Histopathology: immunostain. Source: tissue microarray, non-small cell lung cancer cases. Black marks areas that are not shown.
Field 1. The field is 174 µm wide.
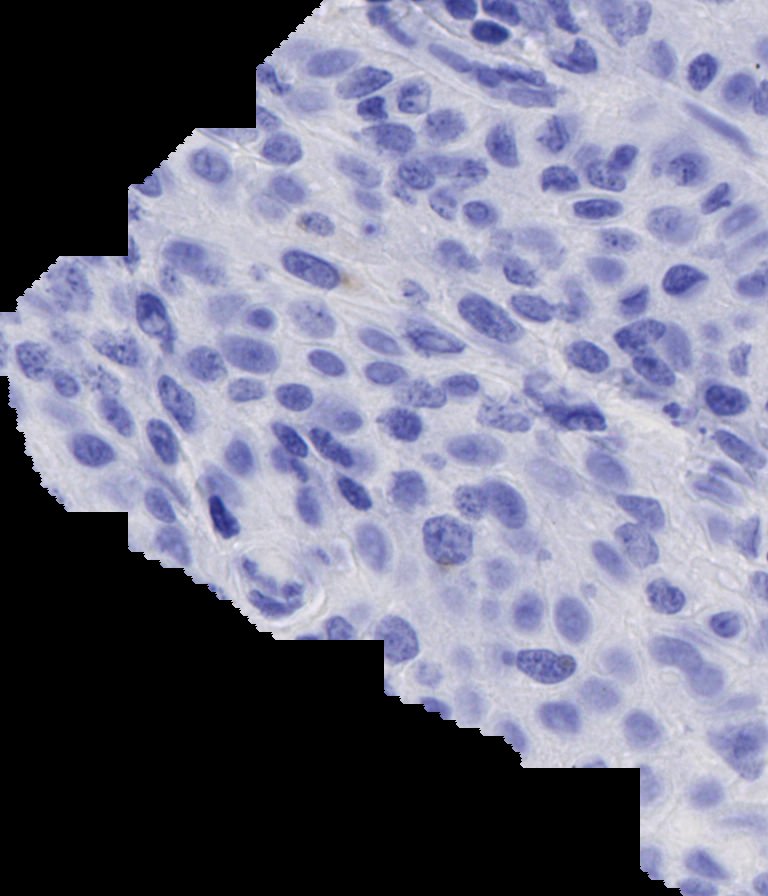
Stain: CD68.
The region was marked as tumor tissue.
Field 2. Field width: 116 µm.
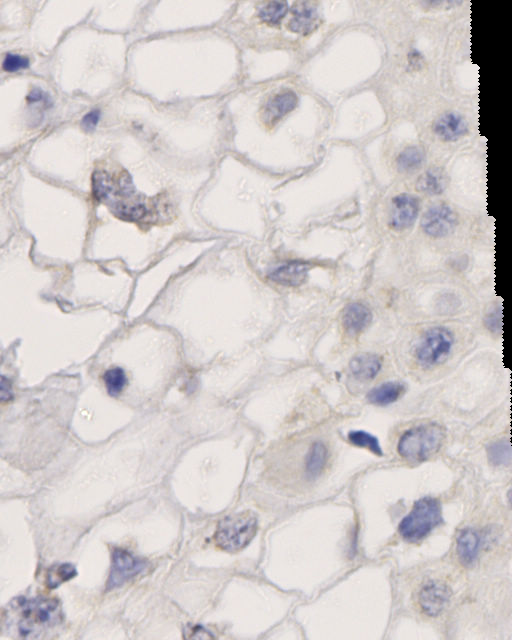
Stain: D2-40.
The region was marked as tumor tissue.